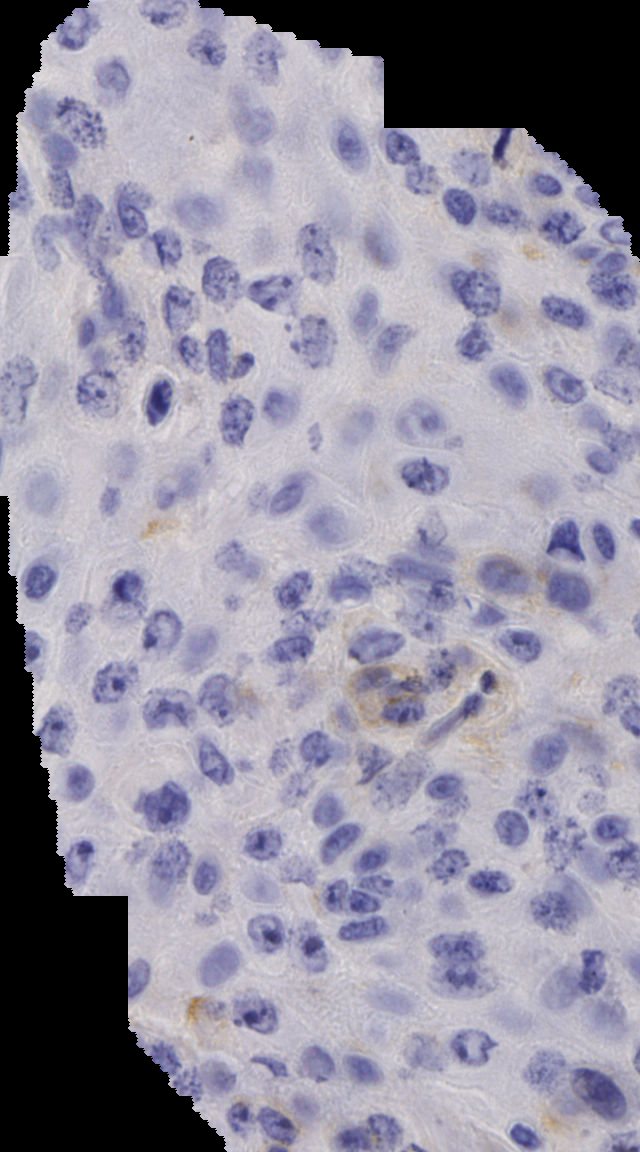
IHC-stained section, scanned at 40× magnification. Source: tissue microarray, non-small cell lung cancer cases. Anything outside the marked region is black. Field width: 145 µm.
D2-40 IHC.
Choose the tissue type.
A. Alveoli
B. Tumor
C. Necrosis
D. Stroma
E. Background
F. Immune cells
B. Tumor